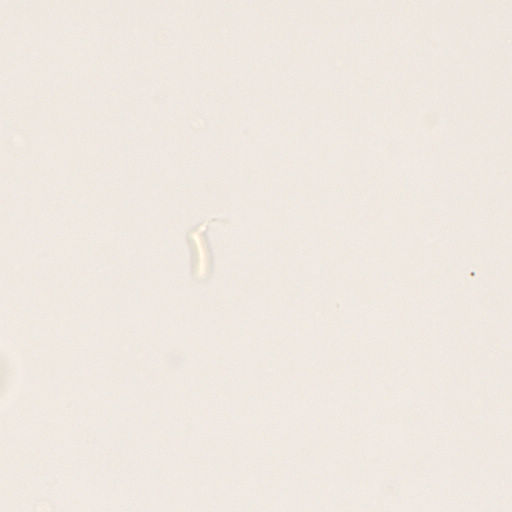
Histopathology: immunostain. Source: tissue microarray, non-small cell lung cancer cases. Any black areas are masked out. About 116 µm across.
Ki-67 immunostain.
Tissue type: background.